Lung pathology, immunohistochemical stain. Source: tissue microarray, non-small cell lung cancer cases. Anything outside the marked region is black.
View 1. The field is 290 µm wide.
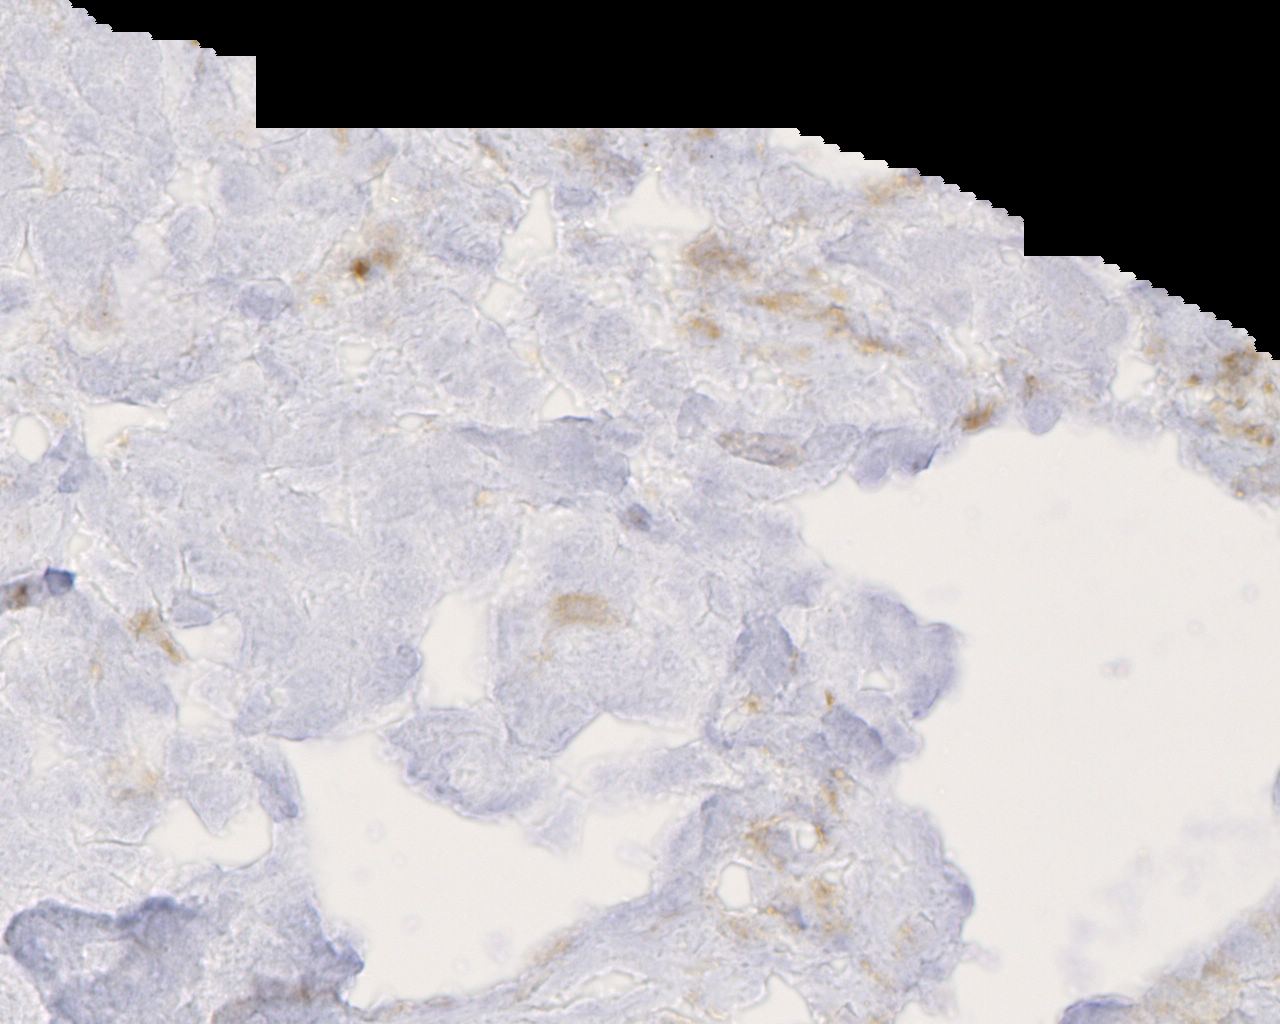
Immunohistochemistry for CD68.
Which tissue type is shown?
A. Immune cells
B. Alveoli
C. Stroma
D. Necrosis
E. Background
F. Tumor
D. Necrosis
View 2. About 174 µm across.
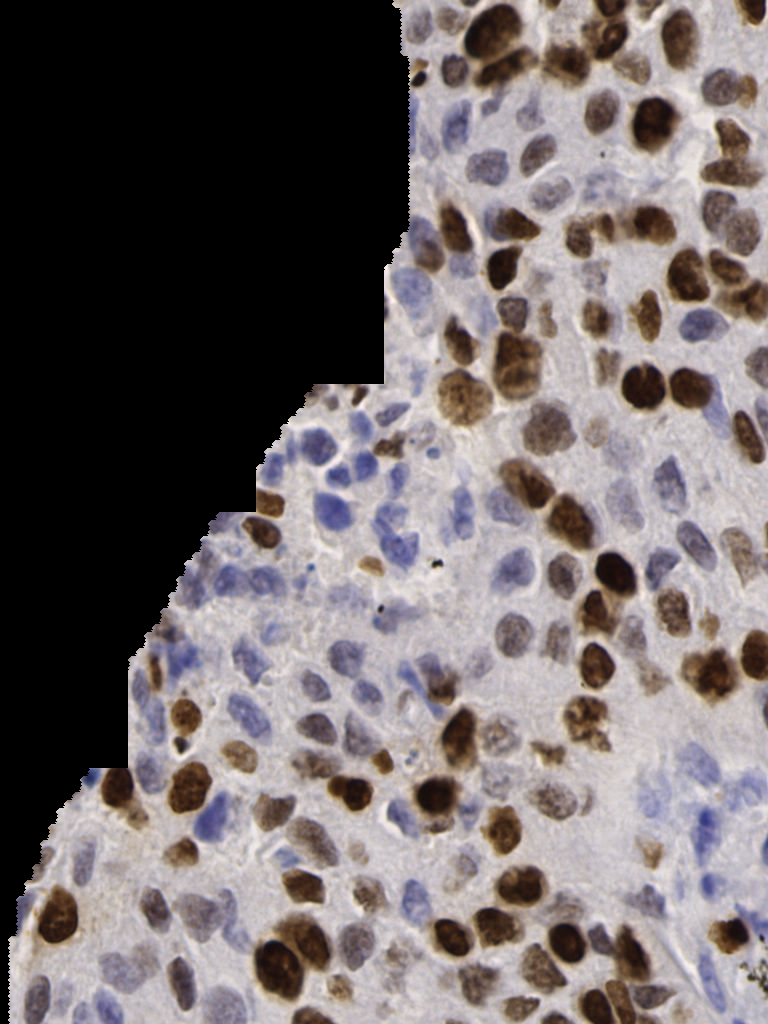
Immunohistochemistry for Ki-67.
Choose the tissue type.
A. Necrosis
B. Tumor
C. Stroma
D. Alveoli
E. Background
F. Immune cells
B. Tumor